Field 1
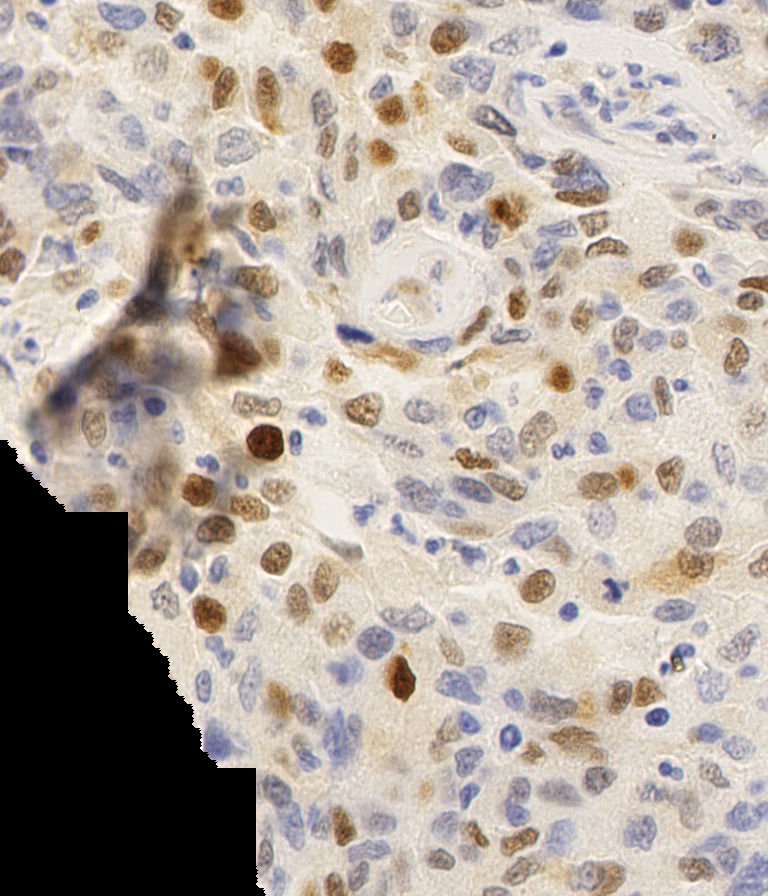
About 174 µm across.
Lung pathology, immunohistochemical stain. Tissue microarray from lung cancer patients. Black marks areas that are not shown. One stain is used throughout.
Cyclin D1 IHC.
The region was marked as tumor tissue.
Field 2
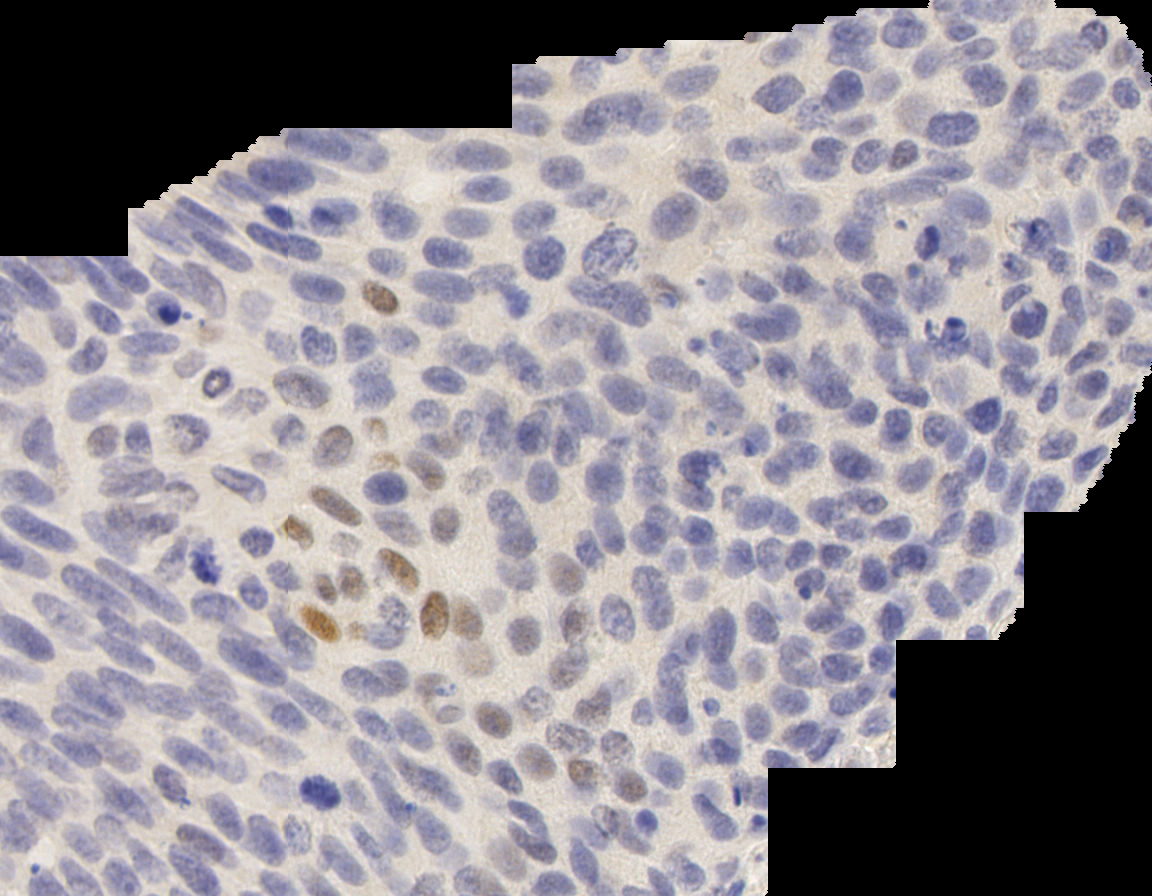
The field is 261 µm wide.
The field consists mainly of tumor tissue.